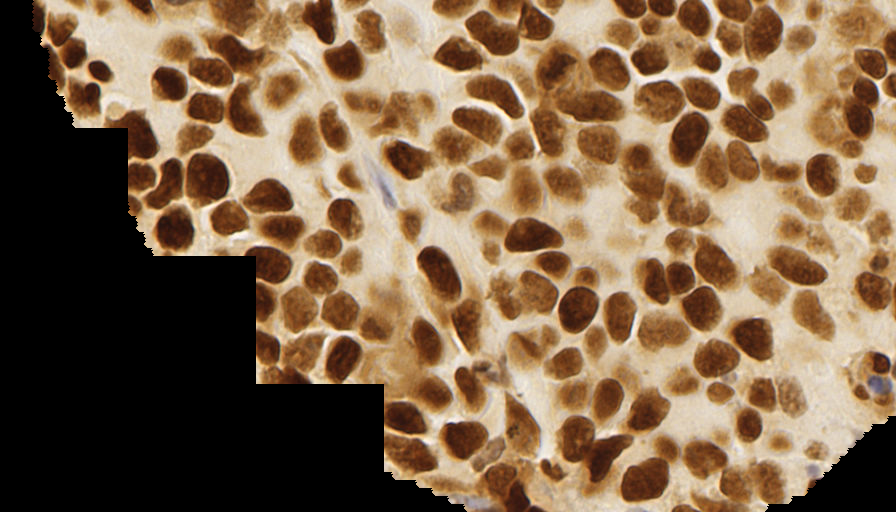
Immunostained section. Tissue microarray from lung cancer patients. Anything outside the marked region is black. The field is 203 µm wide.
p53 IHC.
This field shows tumor.